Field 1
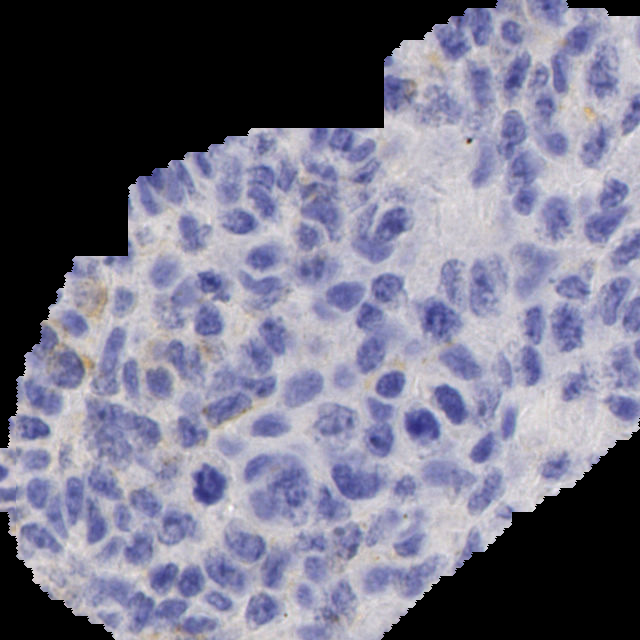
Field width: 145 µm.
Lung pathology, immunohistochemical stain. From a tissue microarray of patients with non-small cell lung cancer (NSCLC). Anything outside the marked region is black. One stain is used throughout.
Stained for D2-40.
This field shows tumor tissue.
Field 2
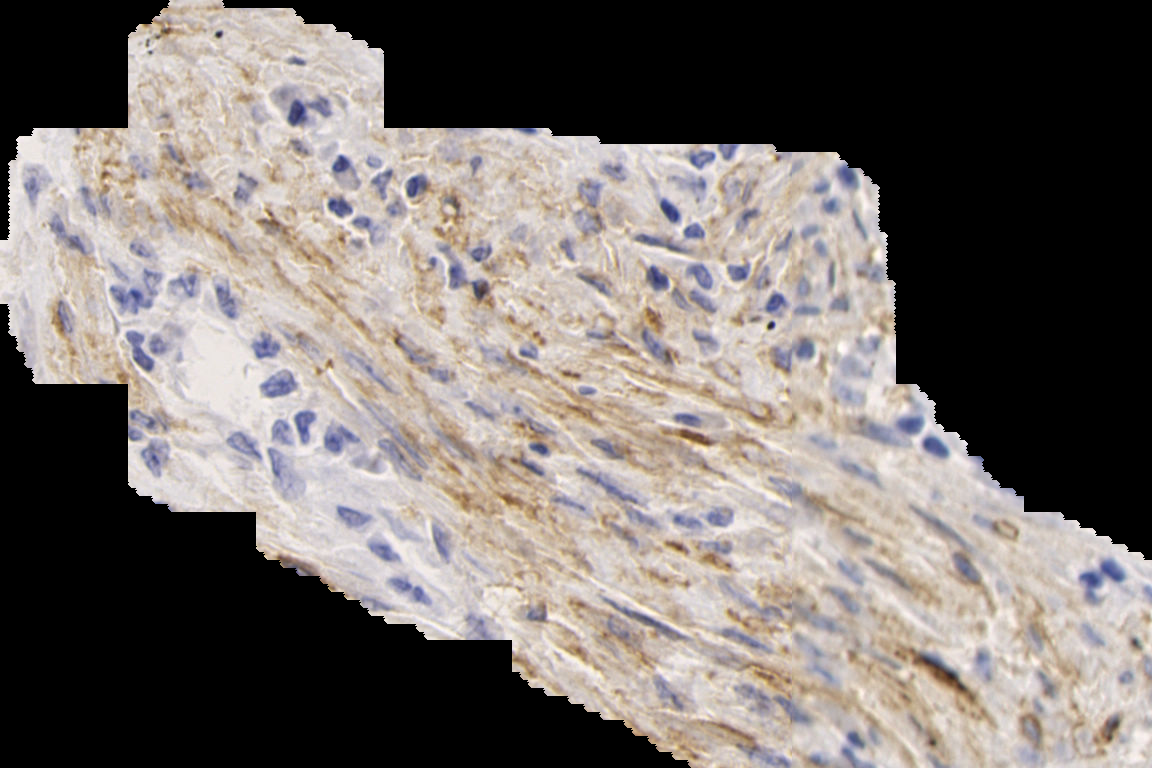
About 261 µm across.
This field shows stromal tissue.
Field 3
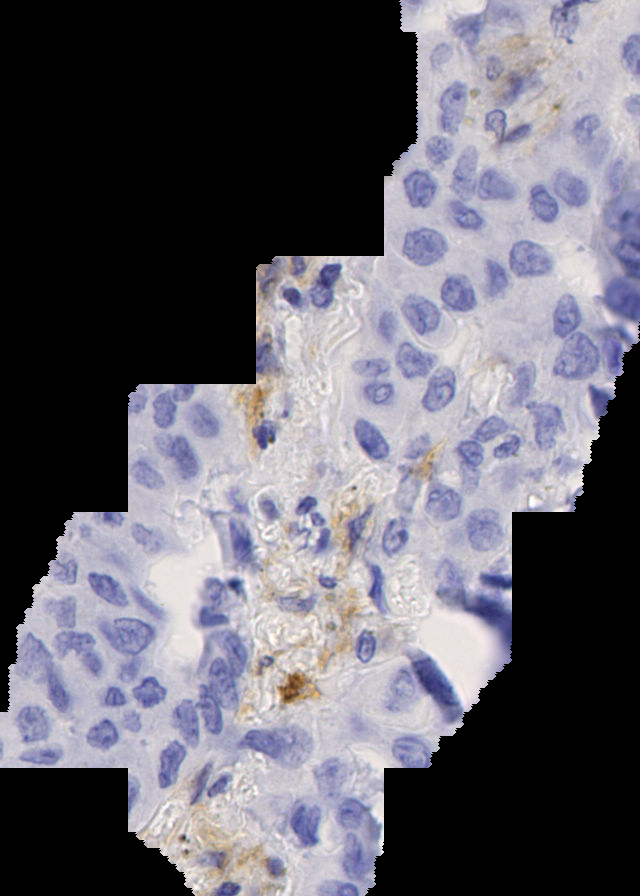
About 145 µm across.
The field consists mainly of tumor tissue.
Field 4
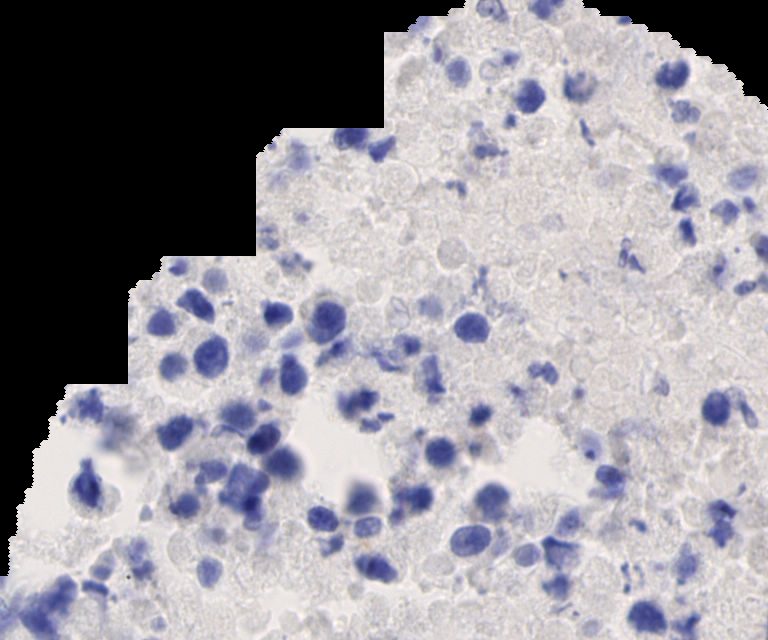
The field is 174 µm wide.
The region was marked as necrotic tissue.